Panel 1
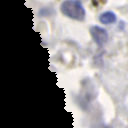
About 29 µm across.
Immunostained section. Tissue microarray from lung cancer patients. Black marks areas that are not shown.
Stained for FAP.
Tissue type: alveolar tissue.
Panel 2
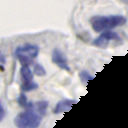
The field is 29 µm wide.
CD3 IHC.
Alveolar tissue.
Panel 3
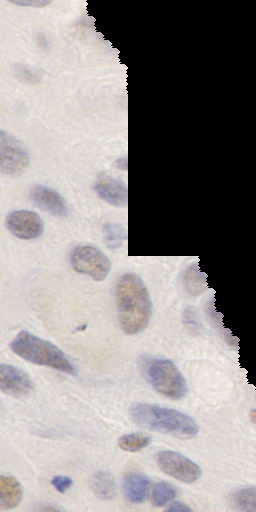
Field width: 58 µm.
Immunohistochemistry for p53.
The region was marked as tumor.